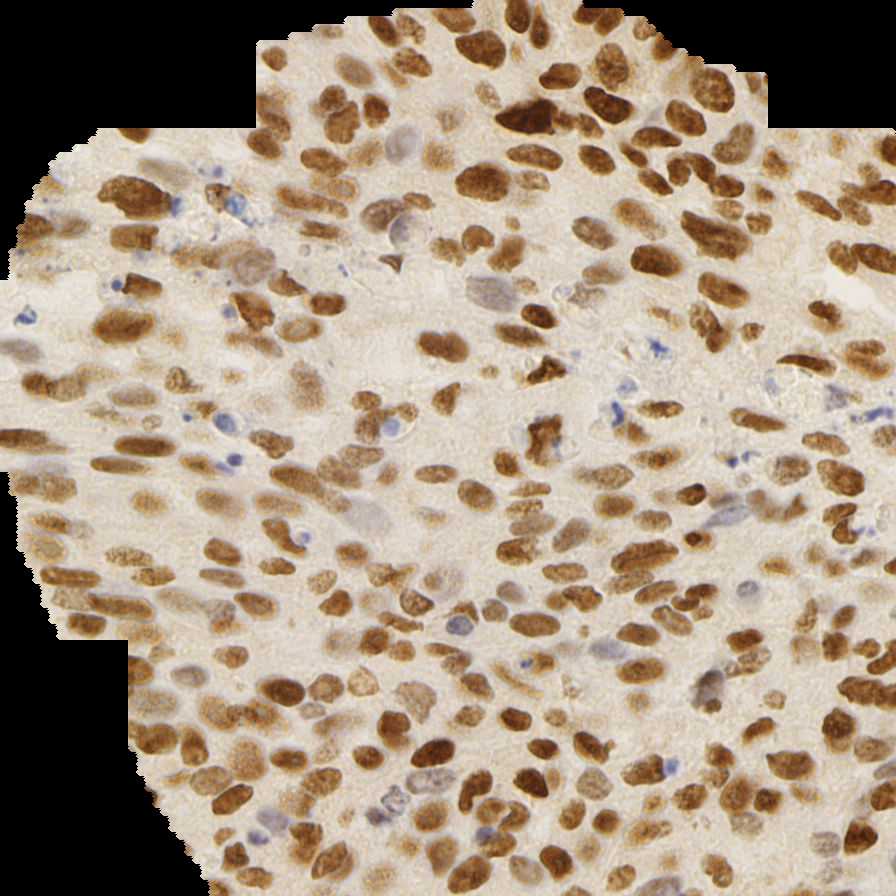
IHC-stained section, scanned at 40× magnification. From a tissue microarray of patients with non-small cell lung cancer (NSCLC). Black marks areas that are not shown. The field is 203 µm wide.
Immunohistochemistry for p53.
The region was marked as tumor.